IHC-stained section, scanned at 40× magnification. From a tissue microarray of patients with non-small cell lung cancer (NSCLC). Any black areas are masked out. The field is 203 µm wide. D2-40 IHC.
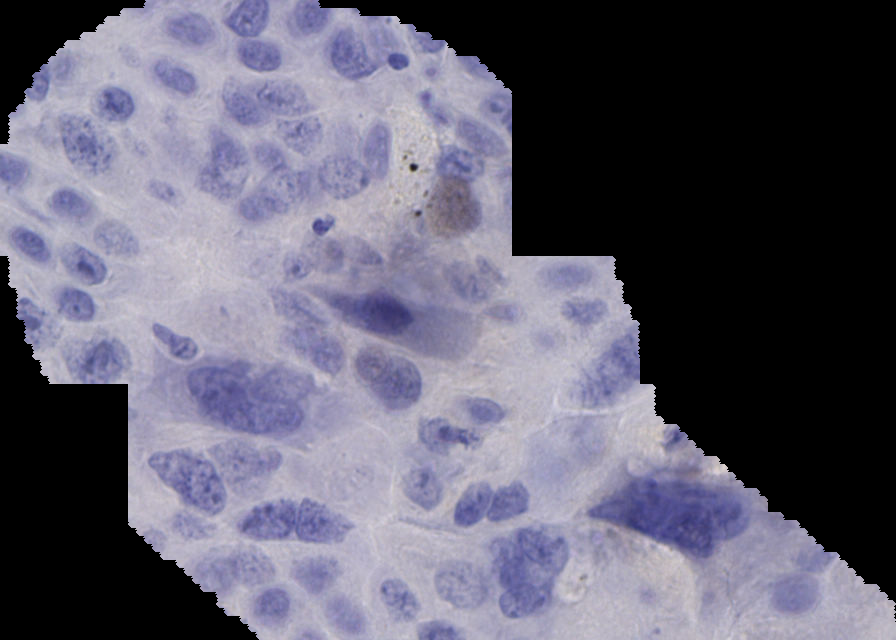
Tumor.